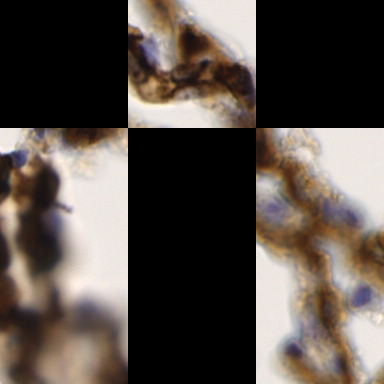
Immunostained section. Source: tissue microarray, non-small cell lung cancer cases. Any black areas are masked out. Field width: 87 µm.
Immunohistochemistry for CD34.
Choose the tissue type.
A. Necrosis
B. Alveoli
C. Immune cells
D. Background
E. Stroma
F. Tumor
B. Alveoli